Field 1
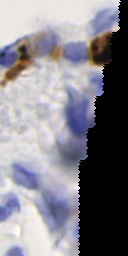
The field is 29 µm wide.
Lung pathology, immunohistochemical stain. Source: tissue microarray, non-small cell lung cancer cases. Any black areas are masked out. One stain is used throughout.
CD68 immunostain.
The region was marked as alveoli.
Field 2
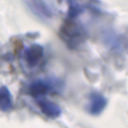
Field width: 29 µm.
This field shows alveoli.